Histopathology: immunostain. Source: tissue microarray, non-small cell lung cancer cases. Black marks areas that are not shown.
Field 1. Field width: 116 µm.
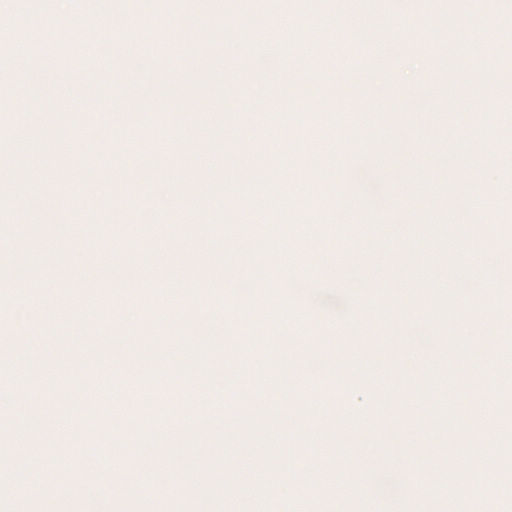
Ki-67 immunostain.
{"tissue": "background"}
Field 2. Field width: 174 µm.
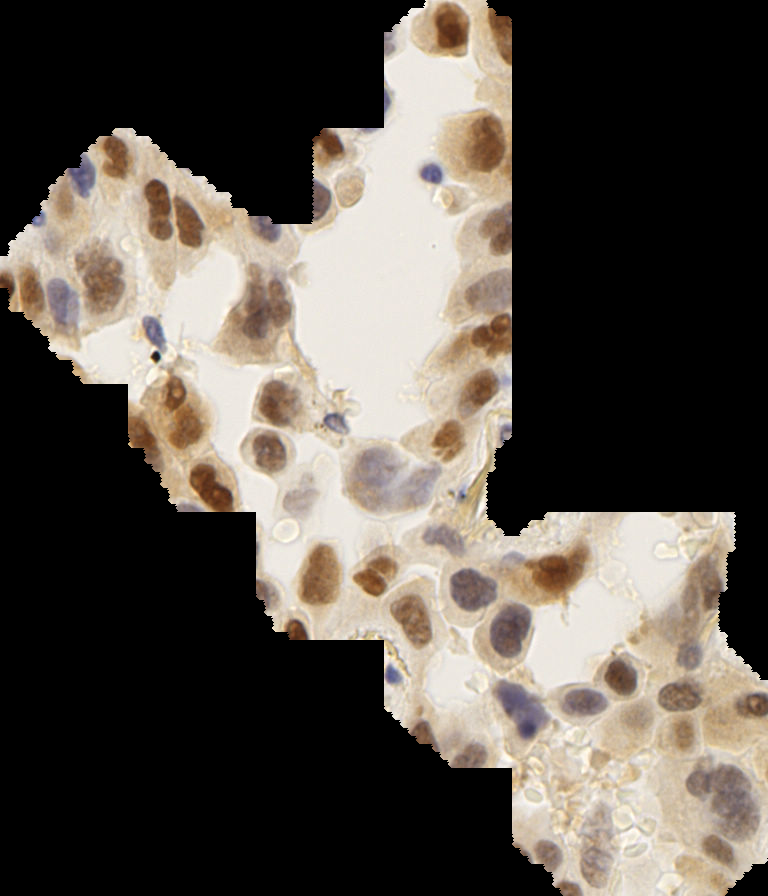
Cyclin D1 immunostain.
{"tissue": "tumor"}
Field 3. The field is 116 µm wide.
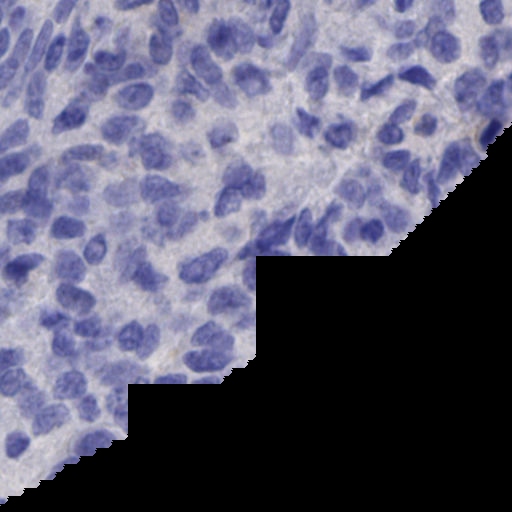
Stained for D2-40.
{"tissue": "tumor"}
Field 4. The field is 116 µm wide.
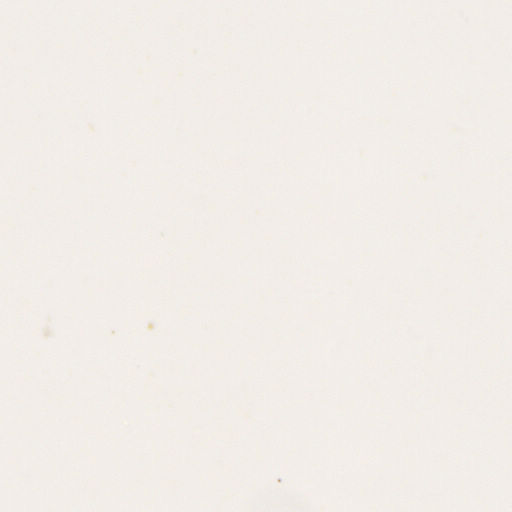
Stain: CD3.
{"tissue": "background"}
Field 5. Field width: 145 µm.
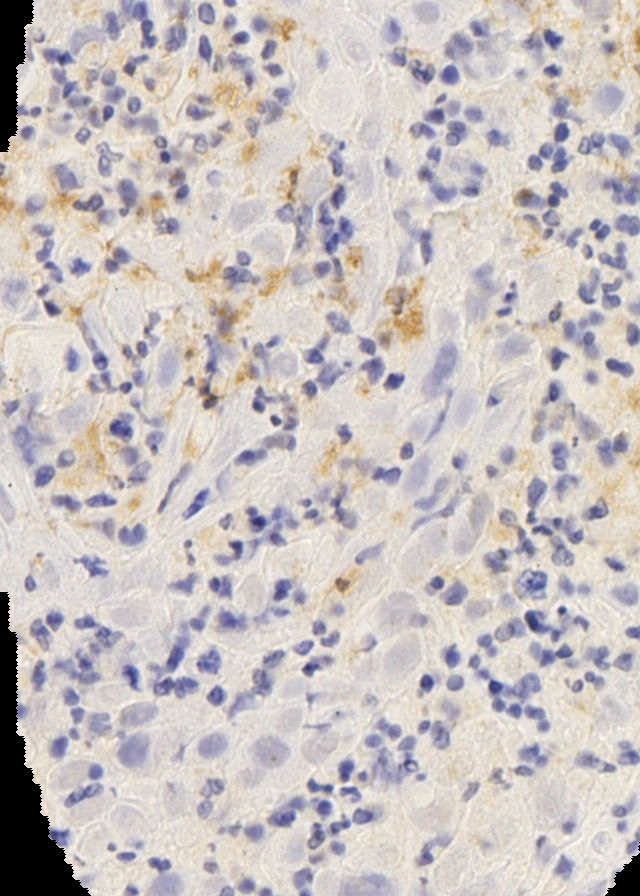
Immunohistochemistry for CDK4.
{"tissue": "stroma"}
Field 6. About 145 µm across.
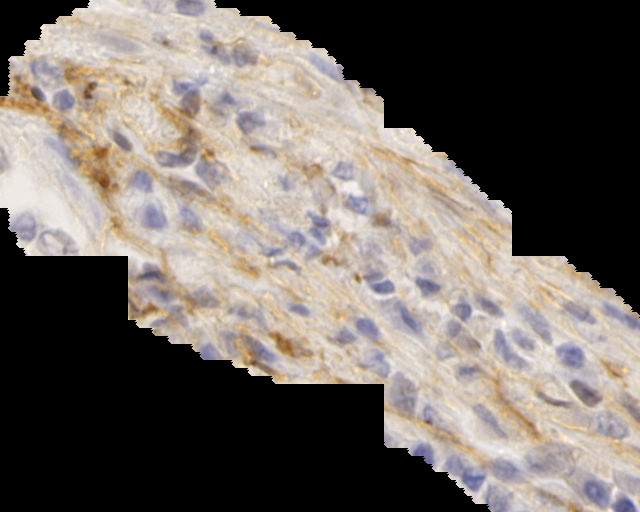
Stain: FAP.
{"tissue": "stroma"}